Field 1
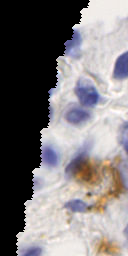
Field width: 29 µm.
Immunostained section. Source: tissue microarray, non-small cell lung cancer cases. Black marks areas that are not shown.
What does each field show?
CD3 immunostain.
Alveolar tissue.
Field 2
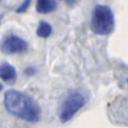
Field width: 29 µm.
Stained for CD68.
Alveolar tissue.